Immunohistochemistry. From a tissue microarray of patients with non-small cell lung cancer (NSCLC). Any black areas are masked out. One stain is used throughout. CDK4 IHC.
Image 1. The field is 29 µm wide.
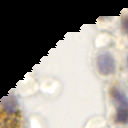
Tissue: alveoli
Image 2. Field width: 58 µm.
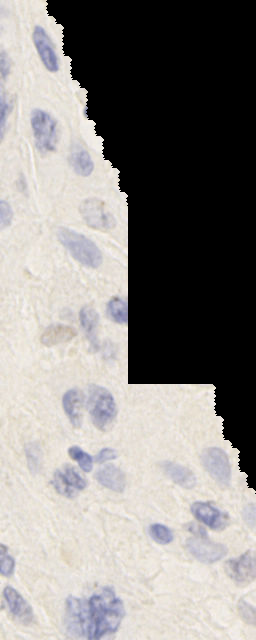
Tissue: tumor